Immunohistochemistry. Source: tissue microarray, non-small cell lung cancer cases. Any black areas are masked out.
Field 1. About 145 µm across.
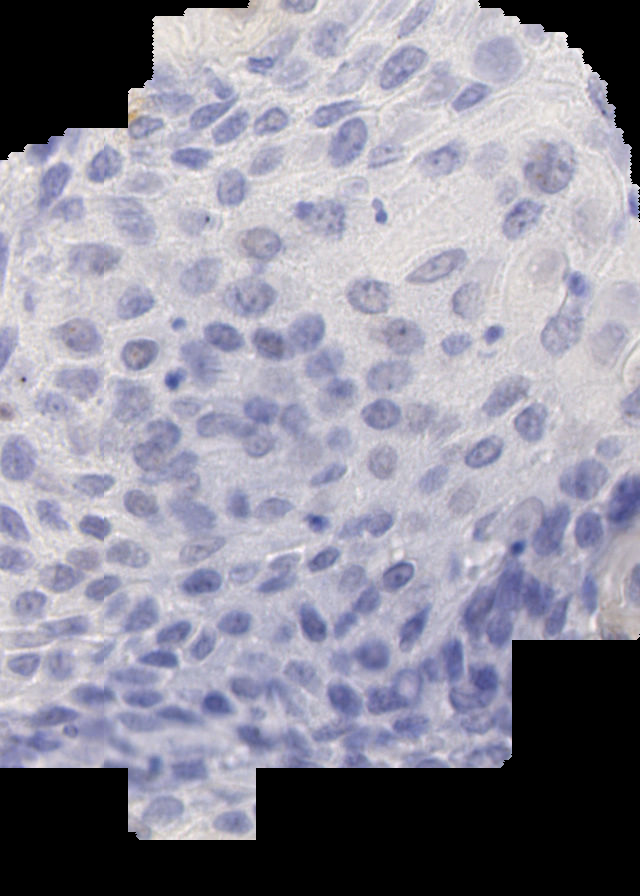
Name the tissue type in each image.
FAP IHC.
Tumor.
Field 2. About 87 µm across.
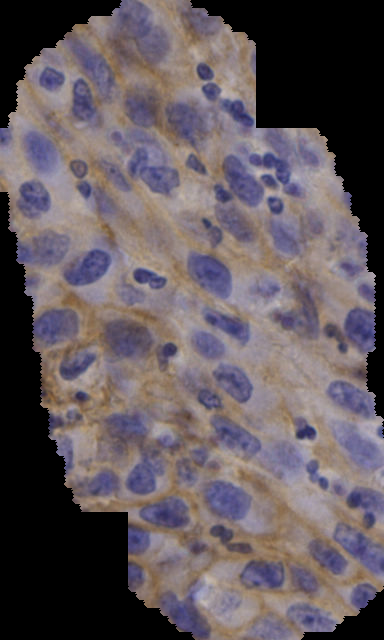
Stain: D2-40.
Tumor.